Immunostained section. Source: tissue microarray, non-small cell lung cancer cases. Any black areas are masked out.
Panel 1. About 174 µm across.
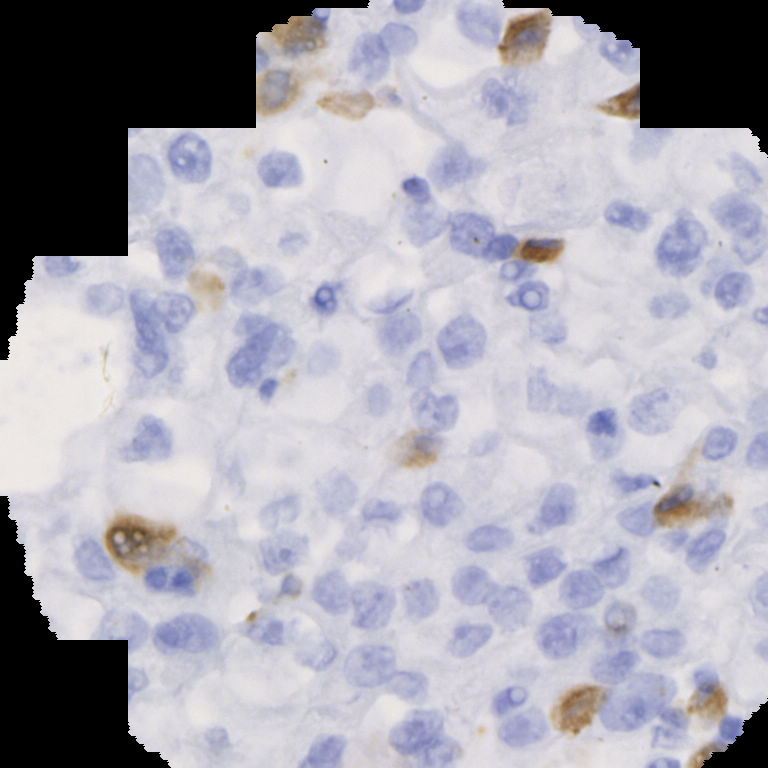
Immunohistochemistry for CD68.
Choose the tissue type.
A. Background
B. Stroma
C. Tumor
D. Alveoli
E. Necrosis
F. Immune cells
C. Tumor
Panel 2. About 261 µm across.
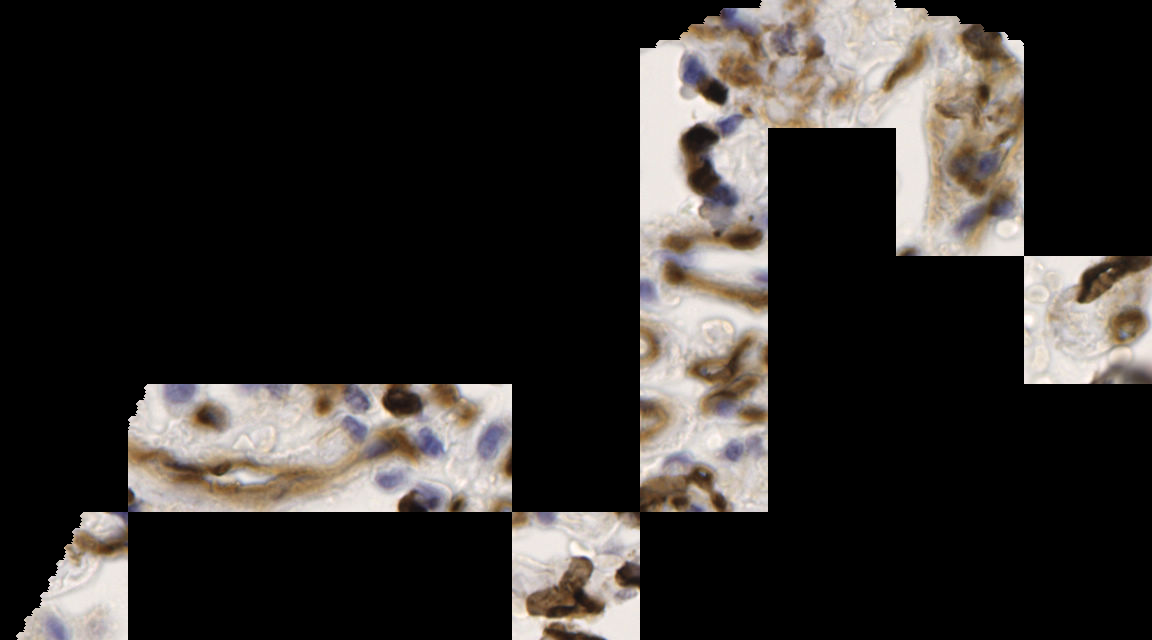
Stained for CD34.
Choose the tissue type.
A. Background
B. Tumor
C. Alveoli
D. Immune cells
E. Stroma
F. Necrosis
C. Alveoli